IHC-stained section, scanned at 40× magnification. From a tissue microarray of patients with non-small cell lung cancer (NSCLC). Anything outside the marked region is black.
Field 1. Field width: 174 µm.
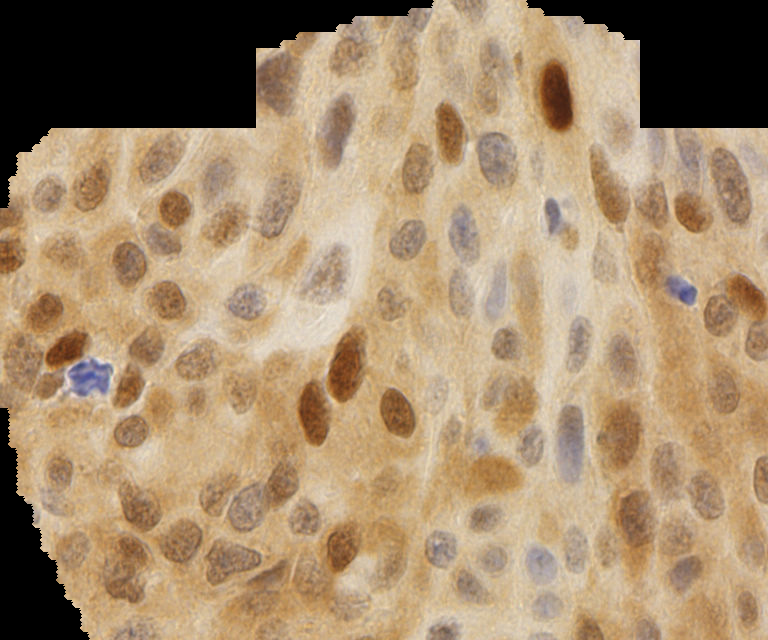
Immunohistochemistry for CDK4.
Tissue type: tumor.
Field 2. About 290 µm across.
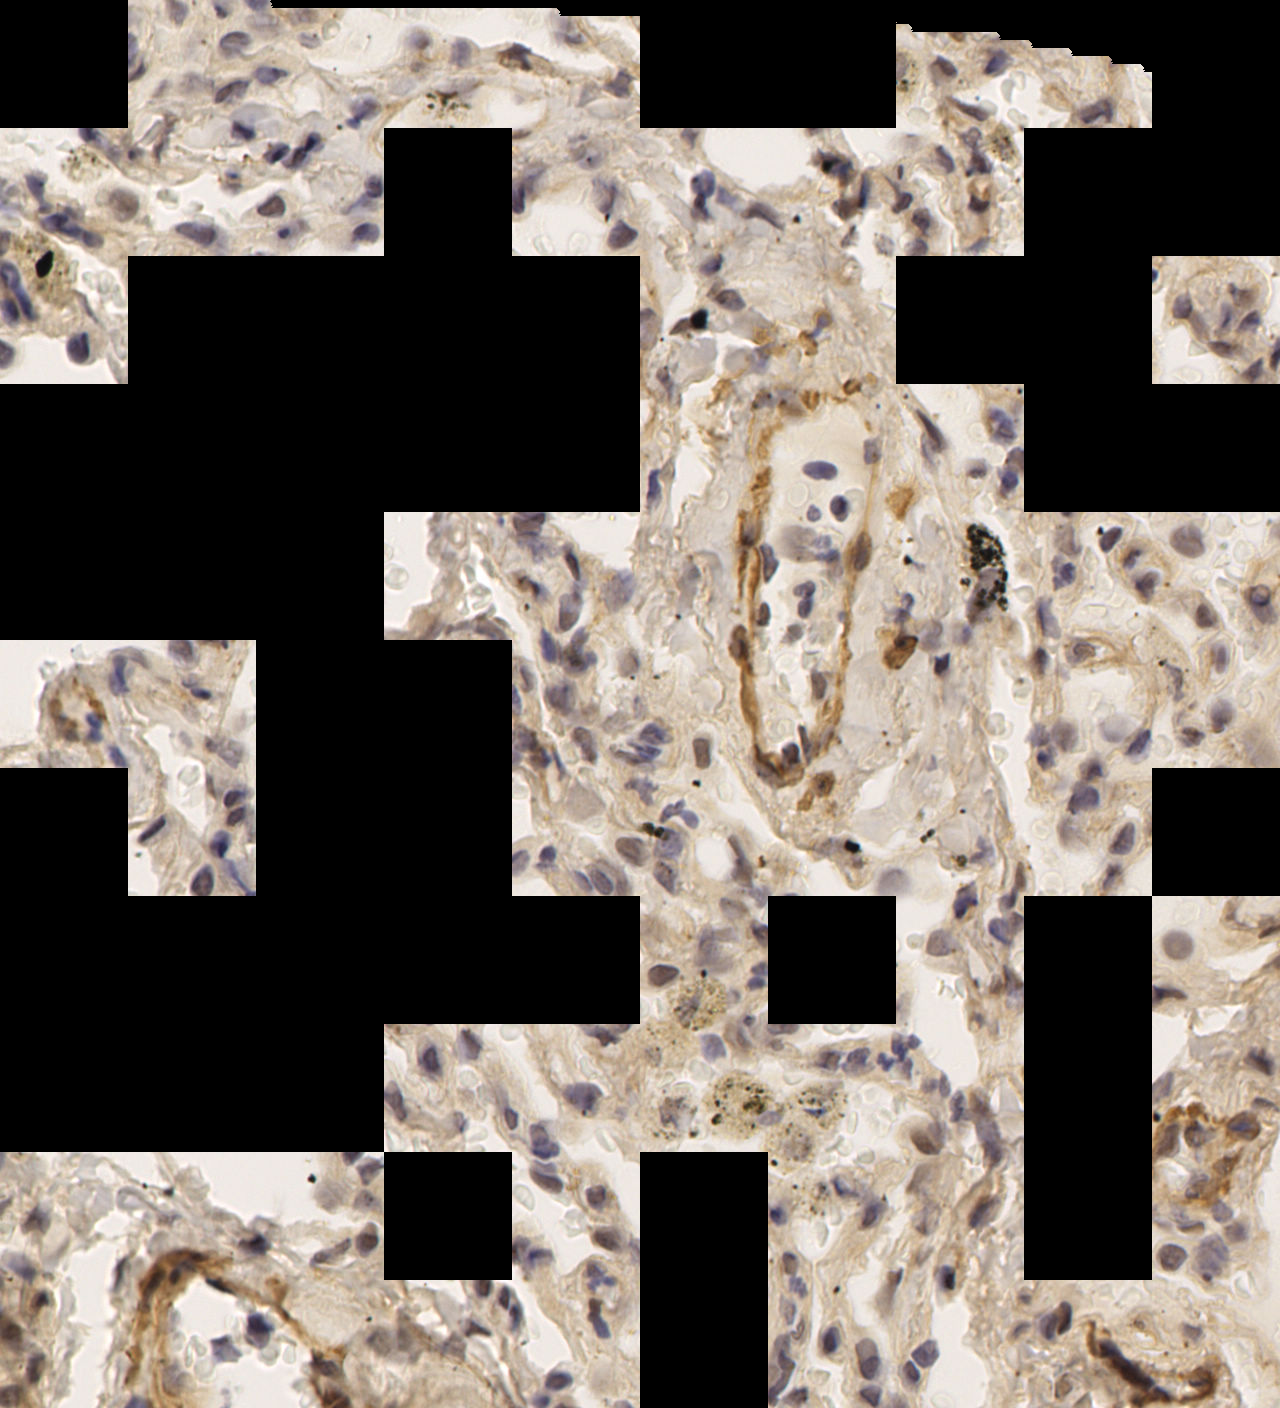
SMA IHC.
The region was marked as alveoli.